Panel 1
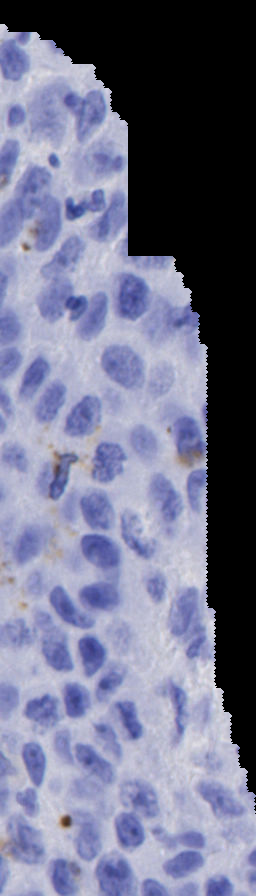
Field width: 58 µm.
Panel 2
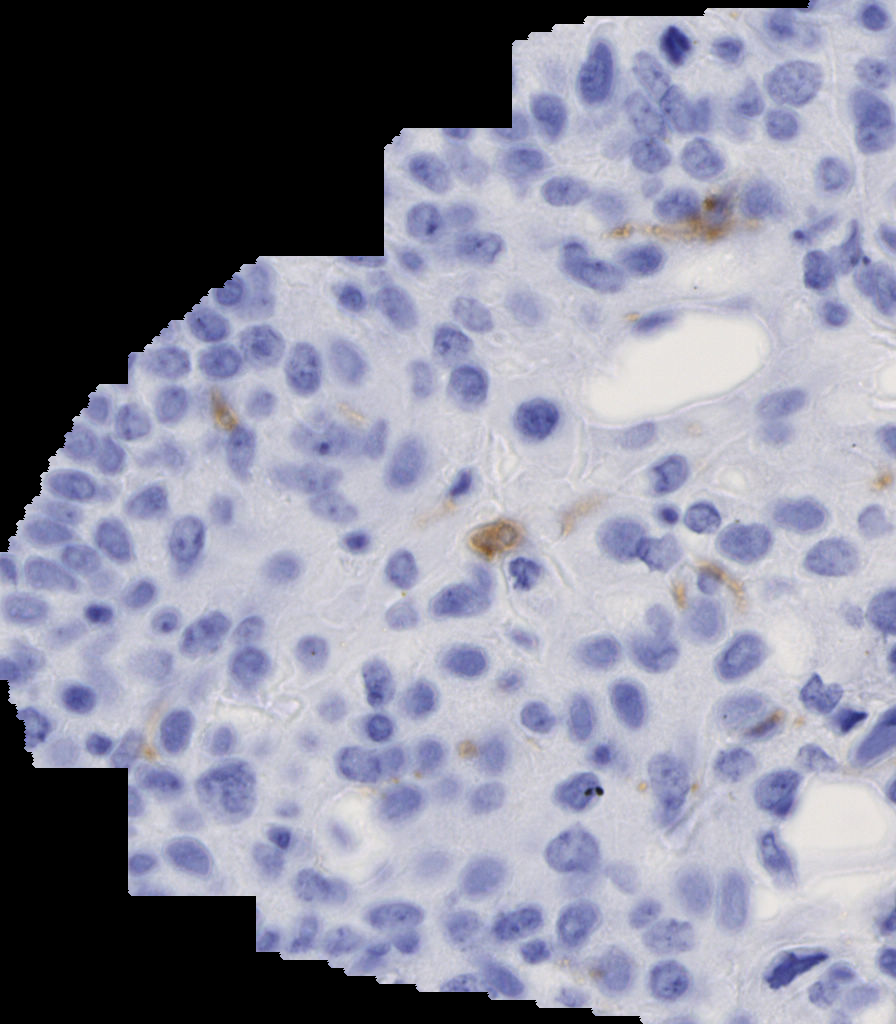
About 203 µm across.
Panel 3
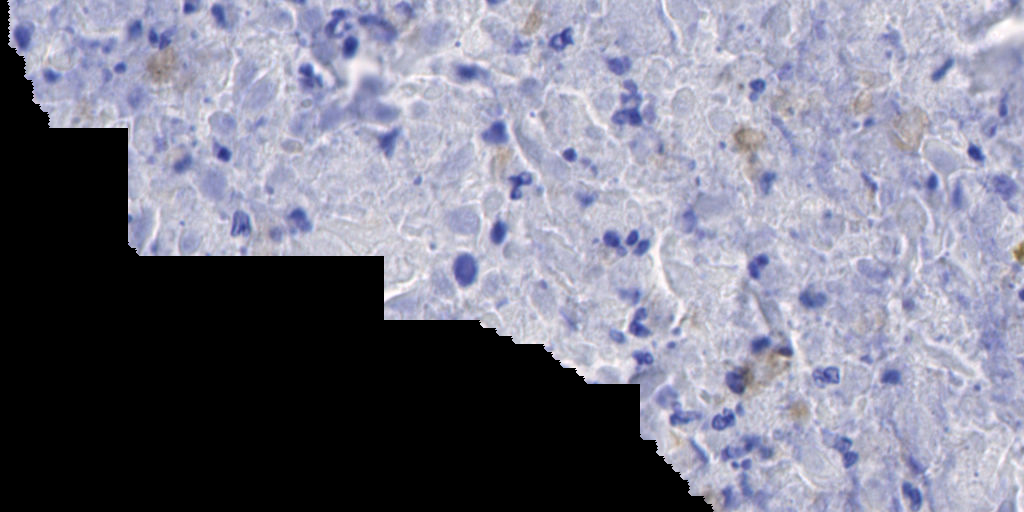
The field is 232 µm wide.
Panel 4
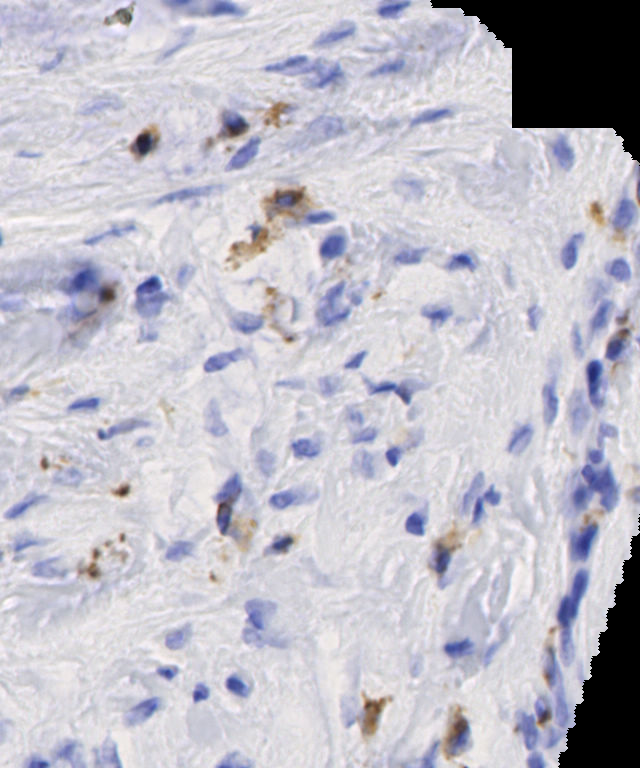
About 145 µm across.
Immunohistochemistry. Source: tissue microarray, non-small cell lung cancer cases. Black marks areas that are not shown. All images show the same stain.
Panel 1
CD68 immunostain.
Tissue type: tumor tissue.
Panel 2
The field consists mainly of tumor tissue.
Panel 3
Predominantly necrosis.
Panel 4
This field shows stroma.